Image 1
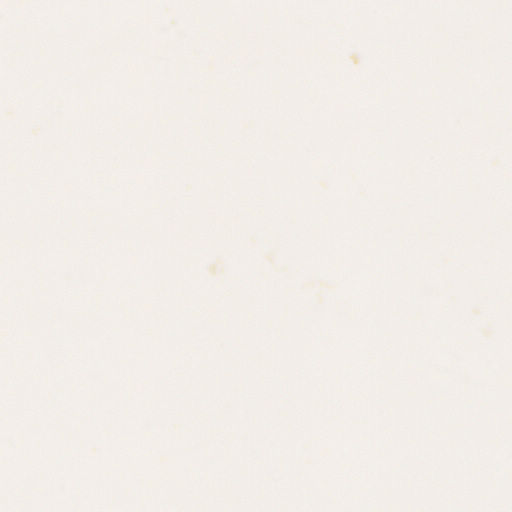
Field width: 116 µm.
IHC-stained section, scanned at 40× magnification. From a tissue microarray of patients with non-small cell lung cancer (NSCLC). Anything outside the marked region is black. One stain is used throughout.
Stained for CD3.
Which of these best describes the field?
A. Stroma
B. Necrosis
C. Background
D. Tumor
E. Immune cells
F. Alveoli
C. Background
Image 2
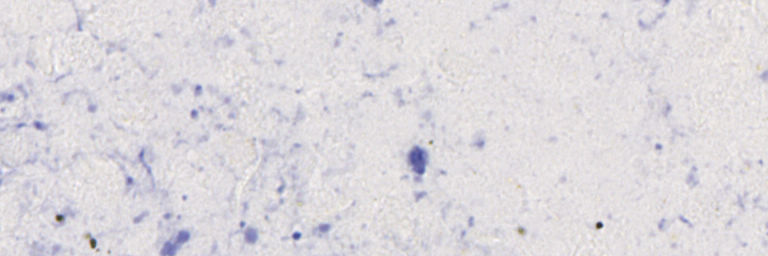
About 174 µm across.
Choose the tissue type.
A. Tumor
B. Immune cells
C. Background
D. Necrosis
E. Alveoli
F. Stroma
D. Necrosis